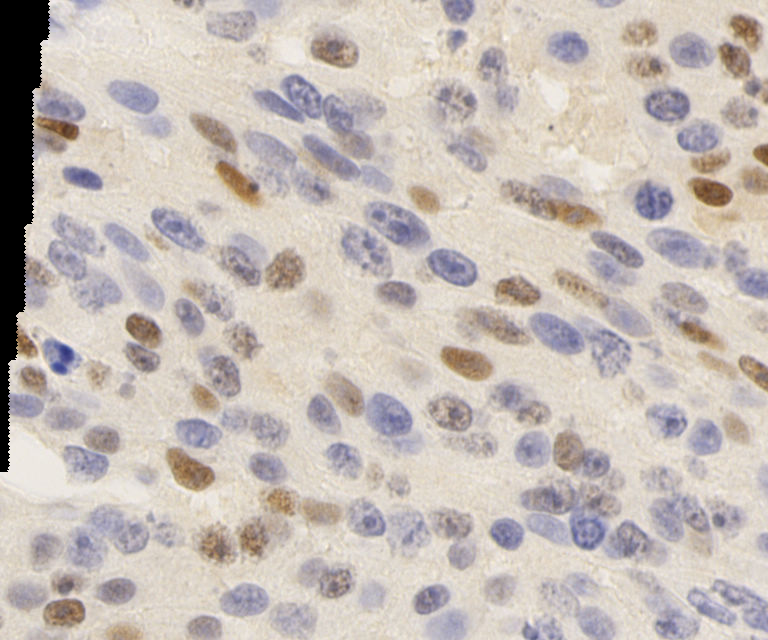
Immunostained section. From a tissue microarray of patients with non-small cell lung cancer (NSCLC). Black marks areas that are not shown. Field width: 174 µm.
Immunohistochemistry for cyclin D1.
Tumor.